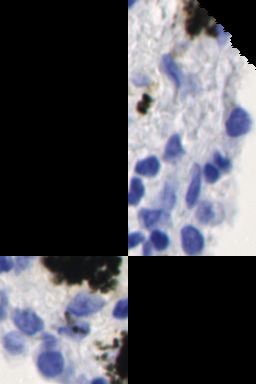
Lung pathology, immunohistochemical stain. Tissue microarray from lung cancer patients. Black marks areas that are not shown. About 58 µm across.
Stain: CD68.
Tissue type: alveoli.